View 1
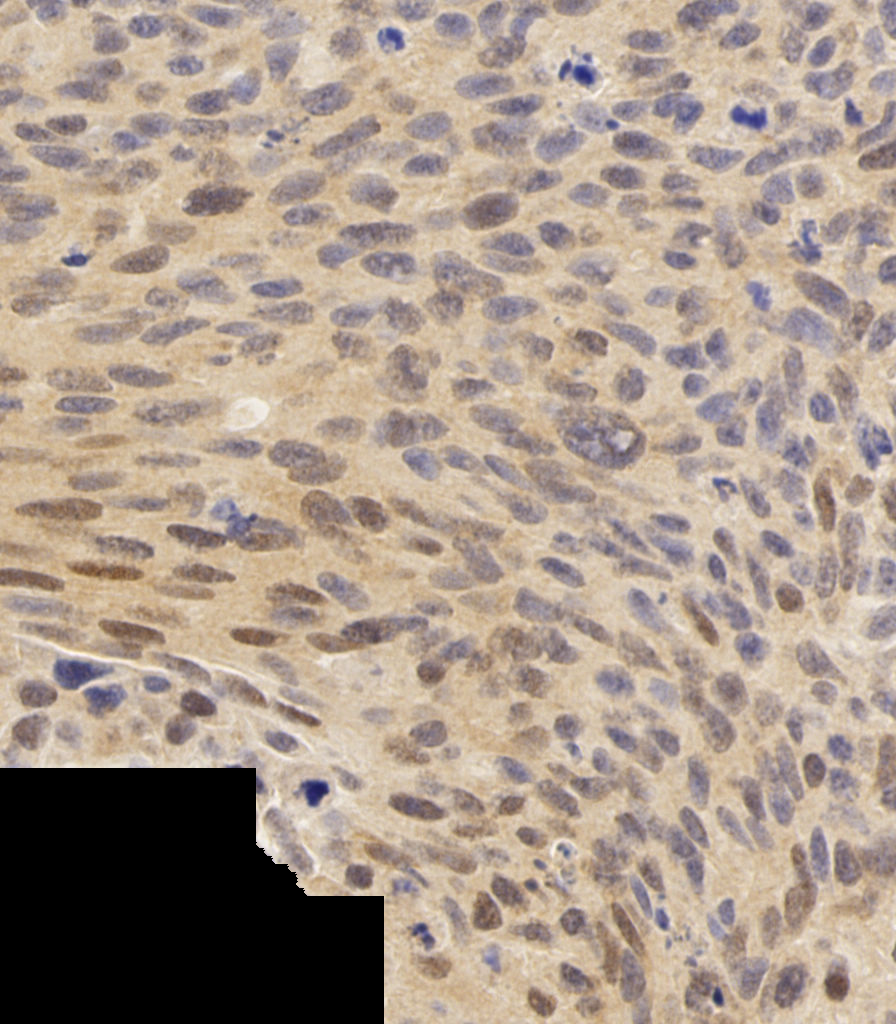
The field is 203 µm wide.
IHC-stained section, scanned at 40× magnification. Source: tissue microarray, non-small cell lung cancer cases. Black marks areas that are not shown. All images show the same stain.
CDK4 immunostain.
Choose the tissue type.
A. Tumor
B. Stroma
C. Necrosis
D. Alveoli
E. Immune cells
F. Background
A. Tumor
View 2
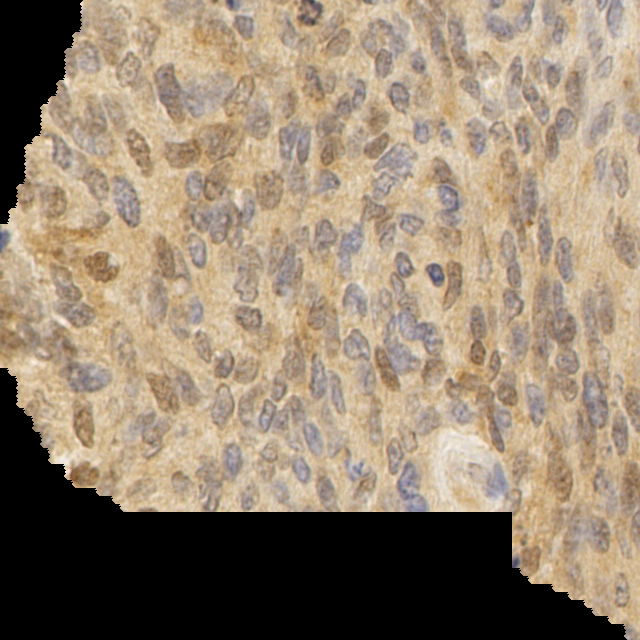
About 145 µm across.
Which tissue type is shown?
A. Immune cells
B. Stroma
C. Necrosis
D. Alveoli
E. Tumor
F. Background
E. Tumor